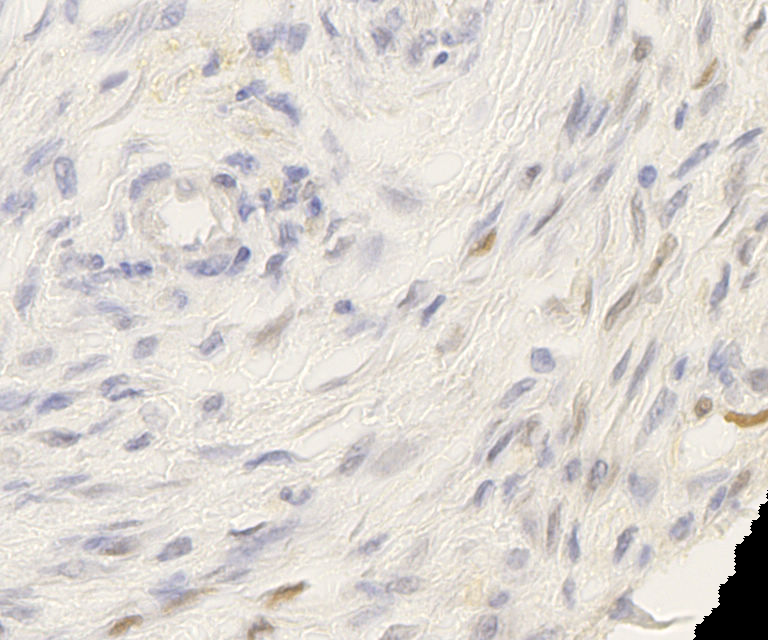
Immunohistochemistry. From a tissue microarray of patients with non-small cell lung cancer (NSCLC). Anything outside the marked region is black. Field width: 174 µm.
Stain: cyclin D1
Tissue: stroma